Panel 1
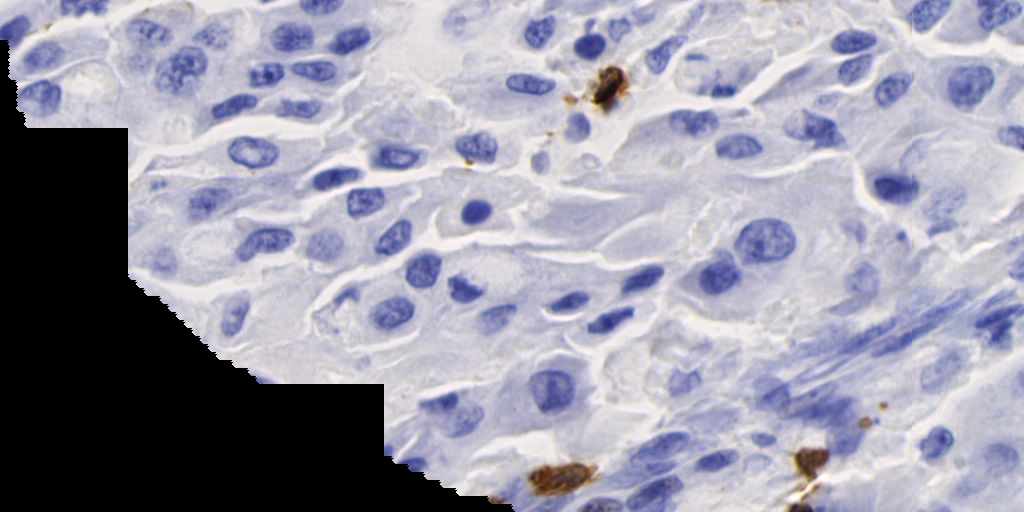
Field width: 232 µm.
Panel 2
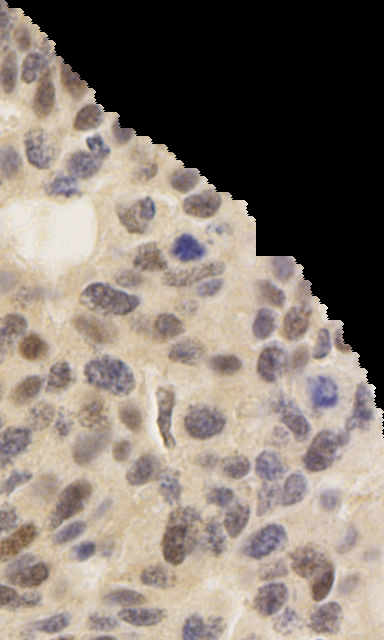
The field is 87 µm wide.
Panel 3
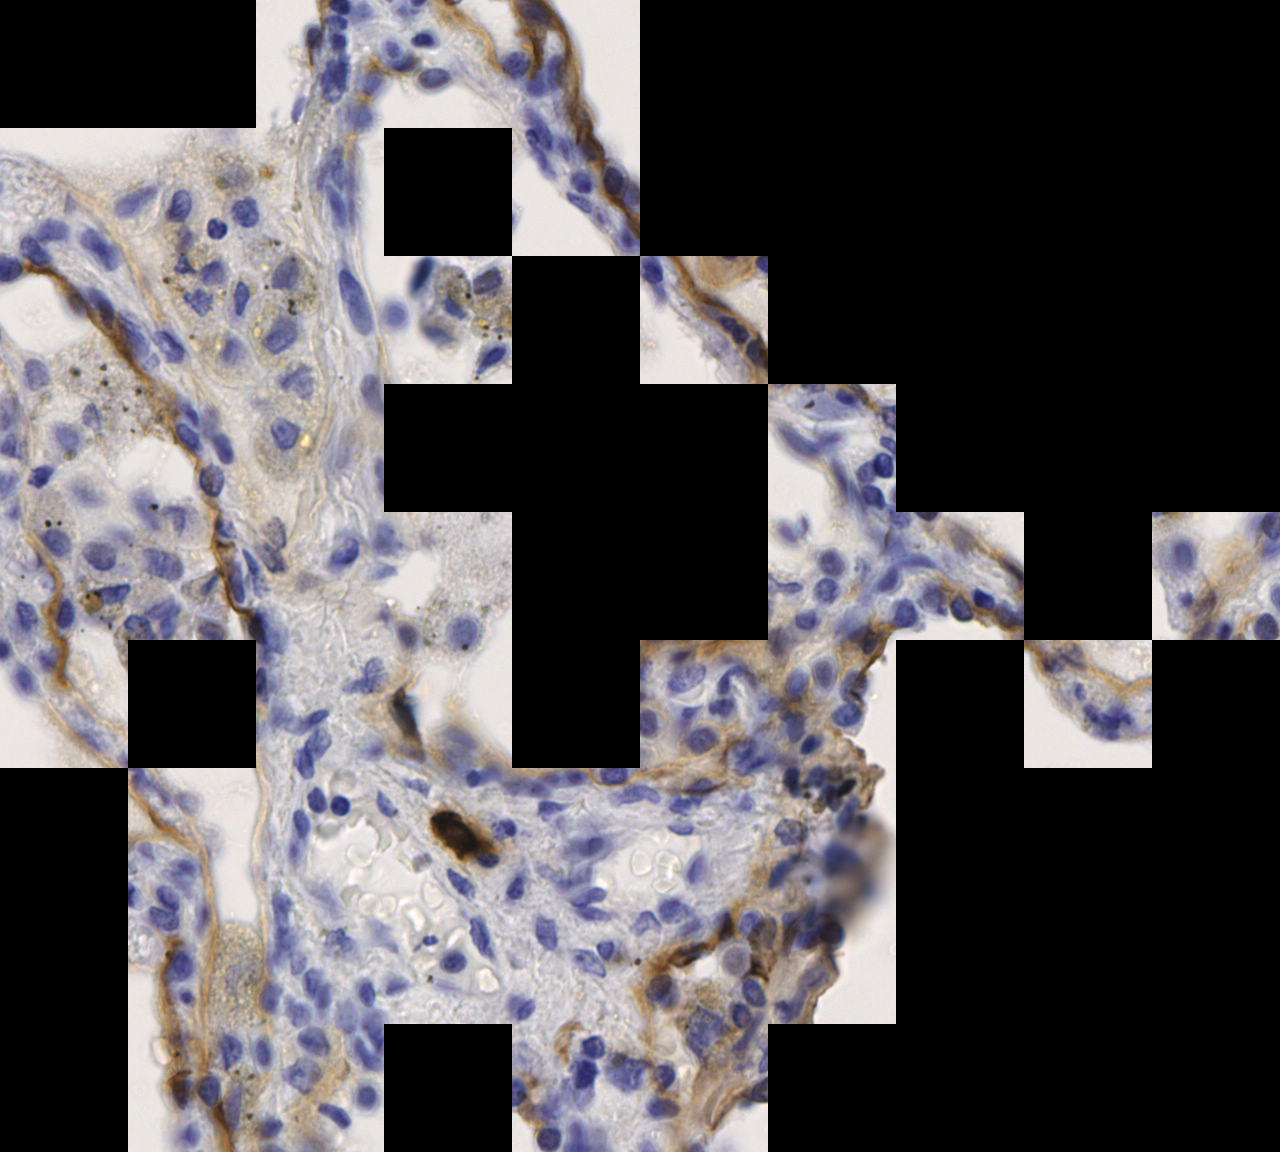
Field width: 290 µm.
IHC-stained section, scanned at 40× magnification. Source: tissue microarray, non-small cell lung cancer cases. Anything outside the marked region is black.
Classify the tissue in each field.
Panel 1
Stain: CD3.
Tumor tissue.
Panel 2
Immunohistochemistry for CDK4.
Tumor tissue.
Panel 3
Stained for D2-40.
Alveoli.